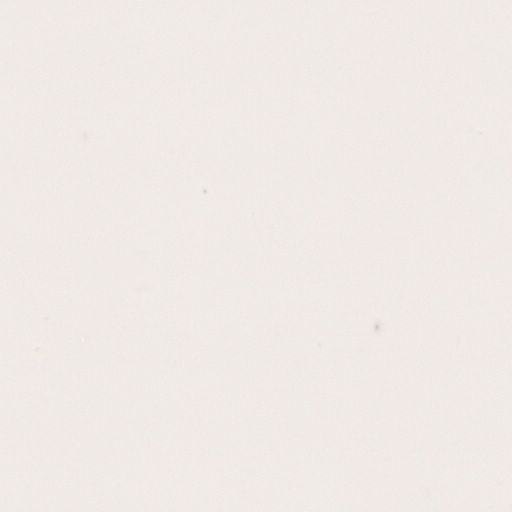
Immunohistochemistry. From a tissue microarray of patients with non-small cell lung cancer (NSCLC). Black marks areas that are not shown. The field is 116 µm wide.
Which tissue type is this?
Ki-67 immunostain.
Background.